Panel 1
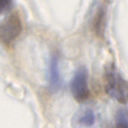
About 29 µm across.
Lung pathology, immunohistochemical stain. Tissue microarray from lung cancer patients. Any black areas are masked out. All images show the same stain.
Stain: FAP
Tissue: alveoli
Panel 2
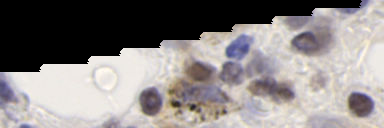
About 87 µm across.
Tissue: alveoli
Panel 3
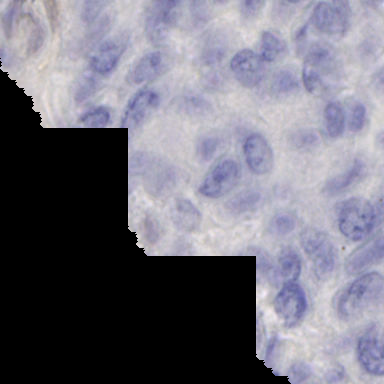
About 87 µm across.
Tissue: tumor
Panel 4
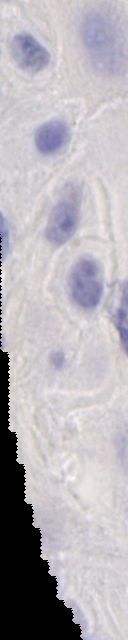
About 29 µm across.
Tissue: tumor